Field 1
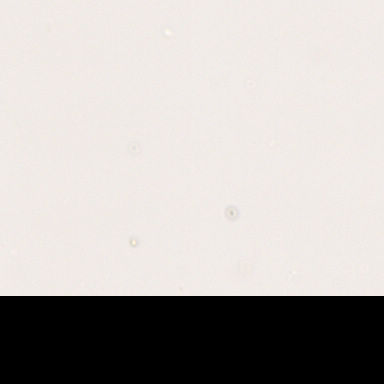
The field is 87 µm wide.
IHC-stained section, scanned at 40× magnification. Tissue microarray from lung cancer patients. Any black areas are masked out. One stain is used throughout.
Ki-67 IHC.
Labeled "background".
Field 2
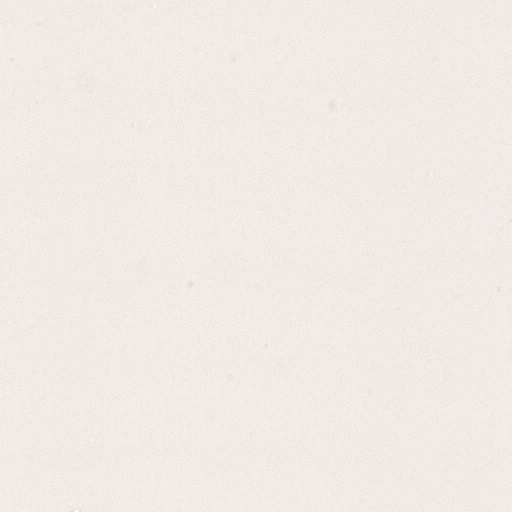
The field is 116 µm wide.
Tissue type: background.
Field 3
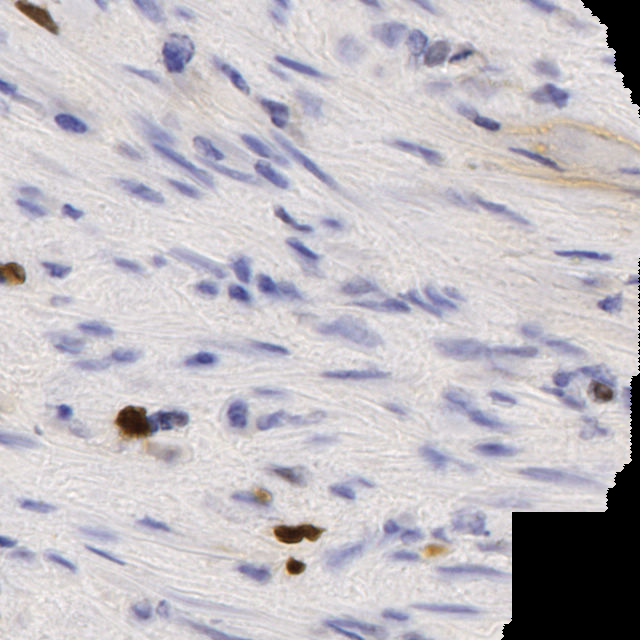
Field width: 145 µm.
The region was marked as stromal tissue.
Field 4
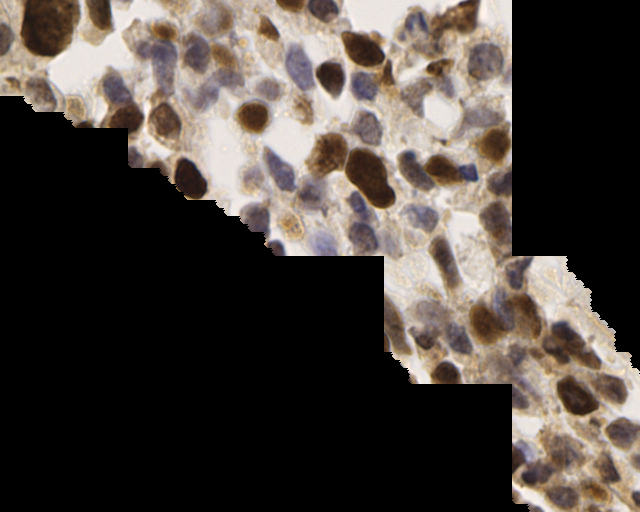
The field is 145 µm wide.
Tissue type: tumor tissue.
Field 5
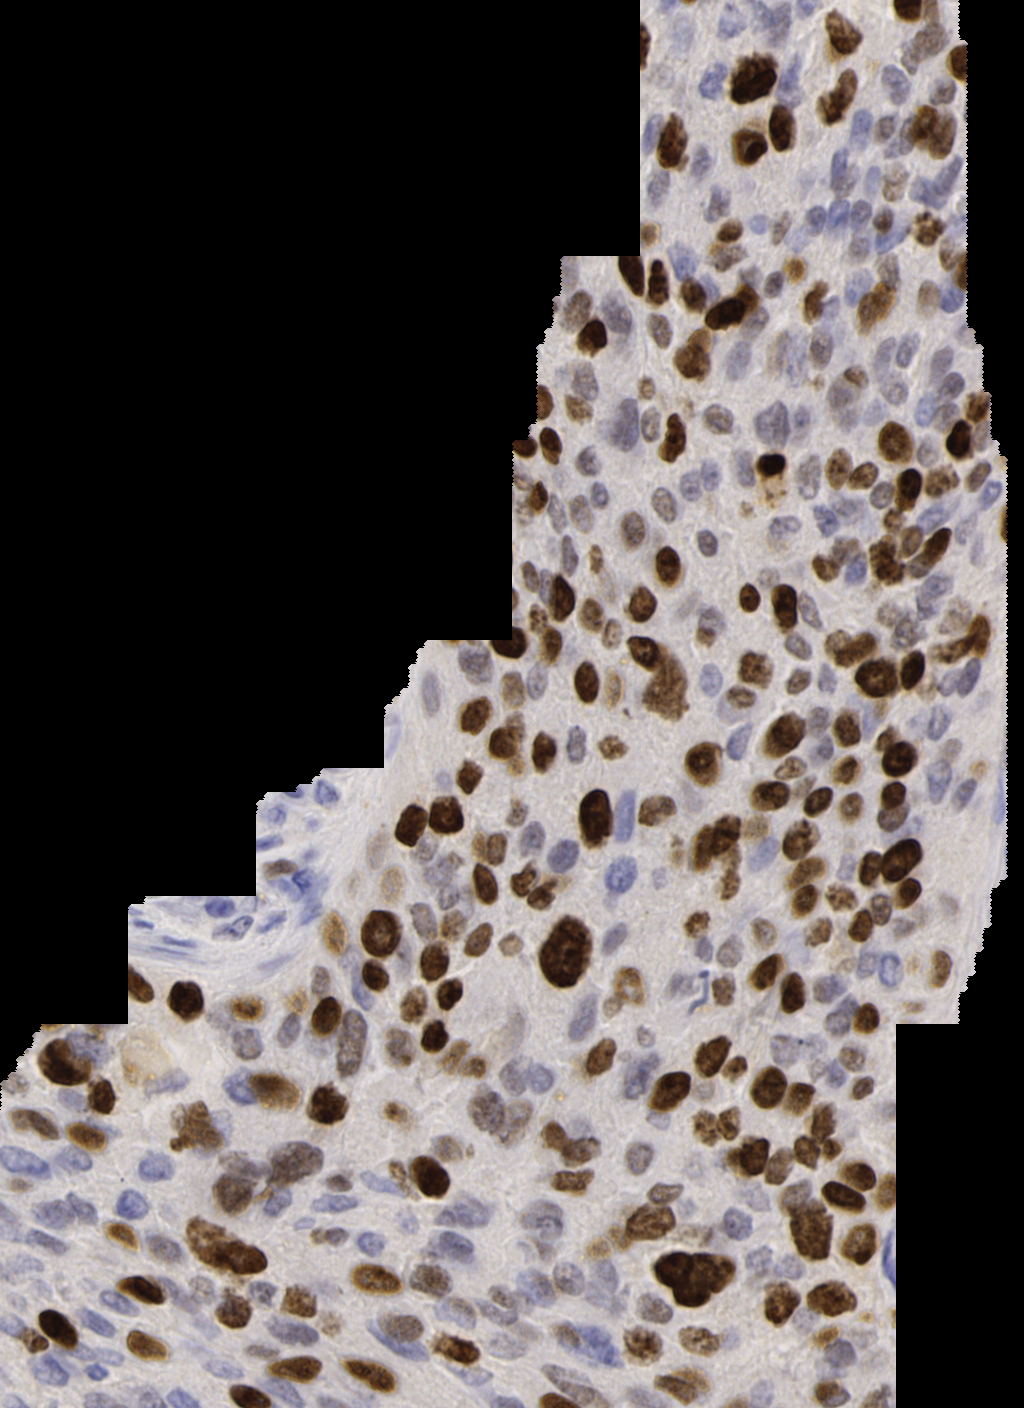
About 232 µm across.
Predominantly tumor tissue.